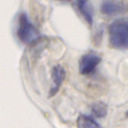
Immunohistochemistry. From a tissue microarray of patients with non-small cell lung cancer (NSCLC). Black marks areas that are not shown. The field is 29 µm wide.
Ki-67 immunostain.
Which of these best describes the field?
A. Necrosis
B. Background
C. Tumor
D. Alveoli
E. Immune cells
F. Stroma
D. Alveoli